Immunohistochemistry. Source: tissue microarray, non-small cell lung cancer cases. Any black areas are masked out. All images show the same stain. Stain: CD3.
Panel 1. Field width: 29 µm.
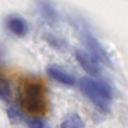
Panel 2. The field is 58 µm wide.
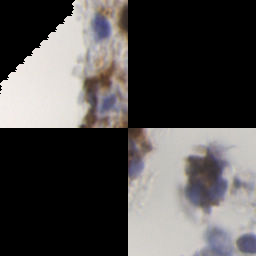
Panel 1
Alveolar tissue.
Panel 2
Predominantly alveolar tissue.